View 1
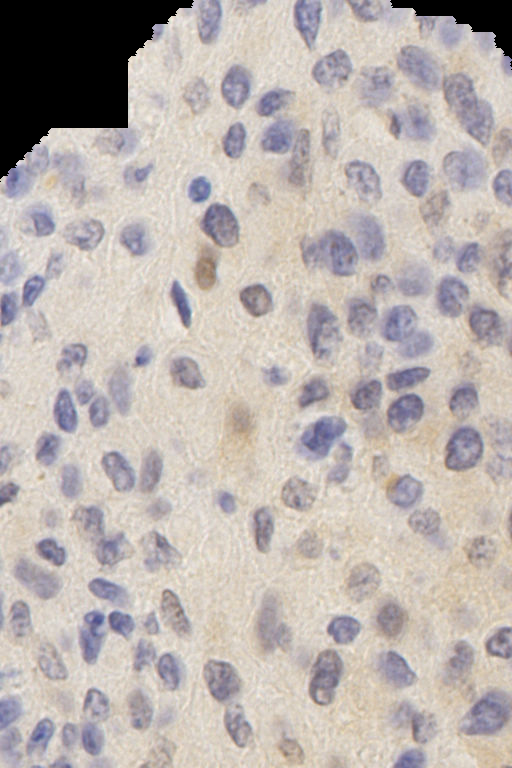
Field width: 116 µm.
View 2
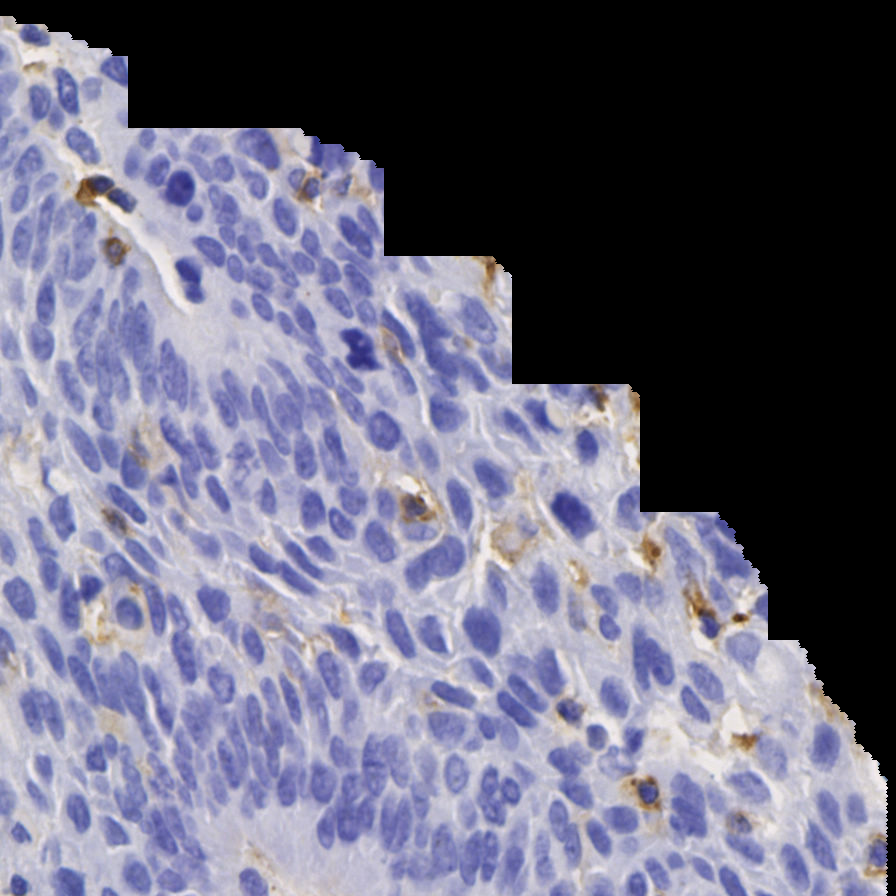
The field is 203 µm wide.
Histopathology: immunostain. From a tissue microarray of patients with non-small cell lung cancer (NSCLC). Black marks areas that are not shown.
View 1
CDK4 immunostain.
{"tissue": "tumor"}
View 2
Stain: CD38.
{"tissue": "tumor"}